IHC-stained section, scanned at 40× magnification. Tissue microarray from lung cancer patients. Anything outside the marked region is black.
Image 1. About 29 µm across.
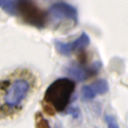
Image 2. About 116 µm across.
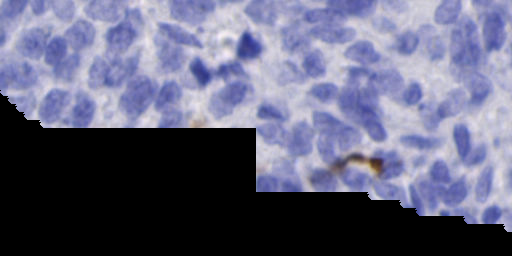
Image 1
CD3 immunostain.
This field shows alveolar tissue.
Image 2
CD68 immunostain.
The field consists mainly of tumor cells.